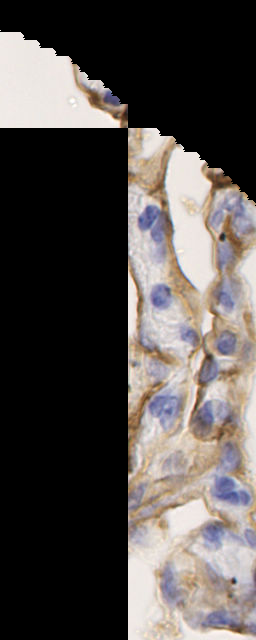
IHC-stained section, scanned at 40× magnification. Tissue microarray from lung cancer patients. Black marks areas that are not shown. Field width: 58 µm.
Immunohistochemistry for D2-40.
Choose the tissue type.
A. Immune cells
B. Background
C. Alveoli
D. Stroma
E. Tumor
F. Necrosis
C. Alveoli